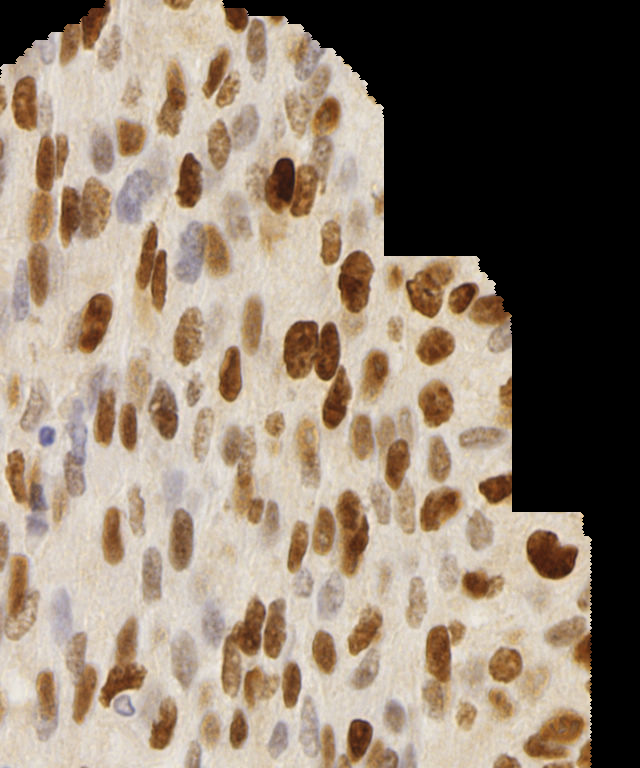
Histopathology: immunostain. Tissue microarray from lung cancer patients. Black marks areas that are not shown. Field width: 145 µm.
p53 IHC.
The region was marked as tumor tissue.